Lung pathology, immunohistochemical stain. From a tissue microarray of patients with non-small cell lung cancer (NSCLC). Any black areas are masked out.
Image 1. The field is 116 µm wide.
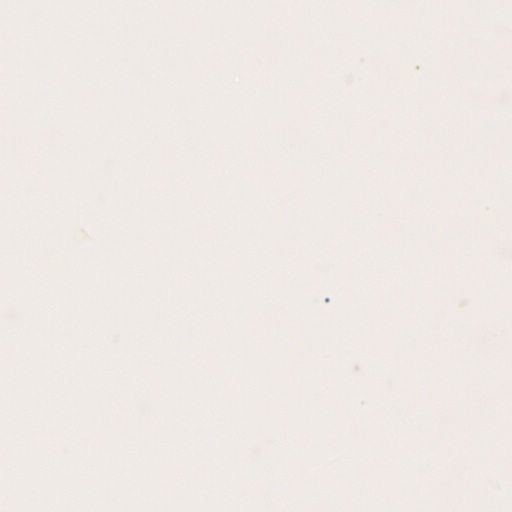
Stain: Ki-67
Tissue: background
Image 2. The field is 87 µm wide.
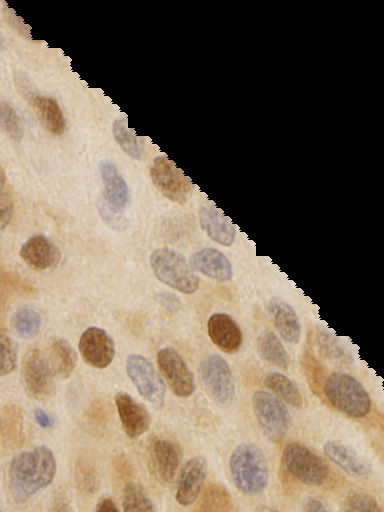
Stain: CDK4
Tissue: tumor
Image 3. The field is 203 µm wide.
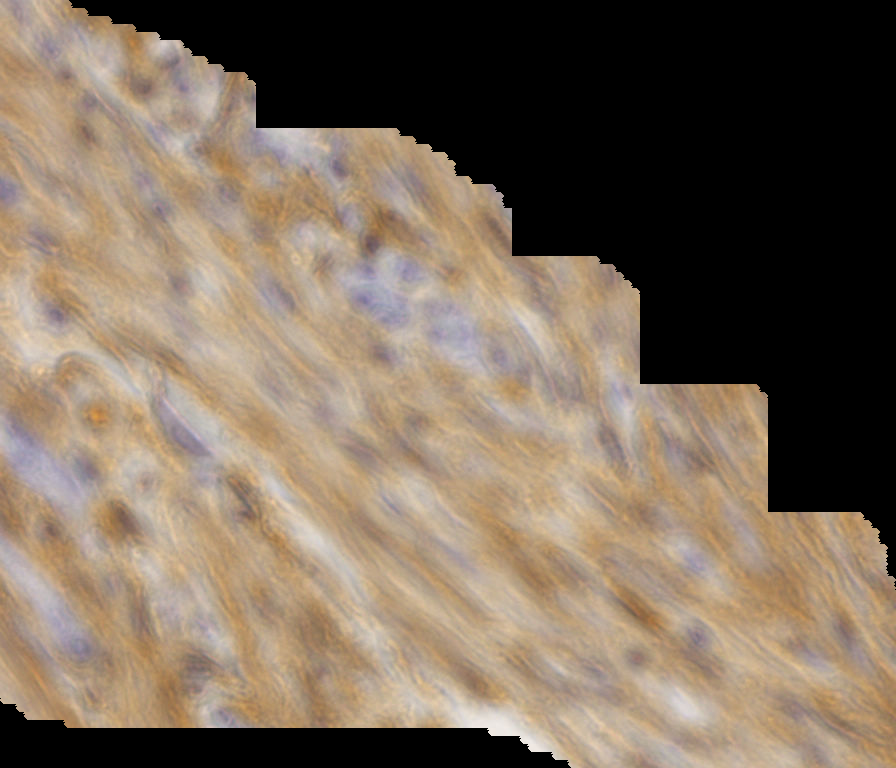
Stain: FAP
Tissue: stroma